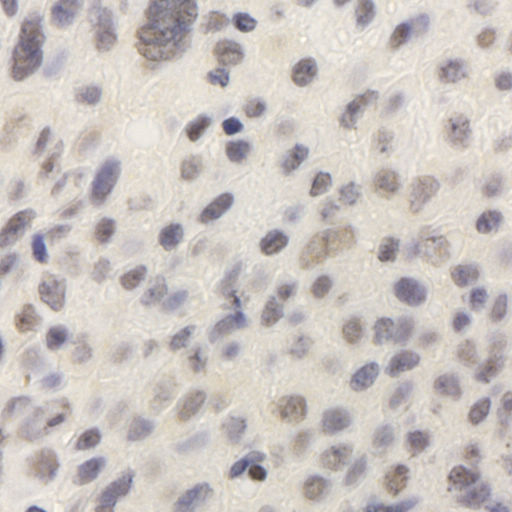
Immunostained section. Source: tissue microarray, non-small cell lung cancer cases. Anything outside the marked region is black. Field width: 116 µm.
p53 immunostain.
This field shows tumor cells.